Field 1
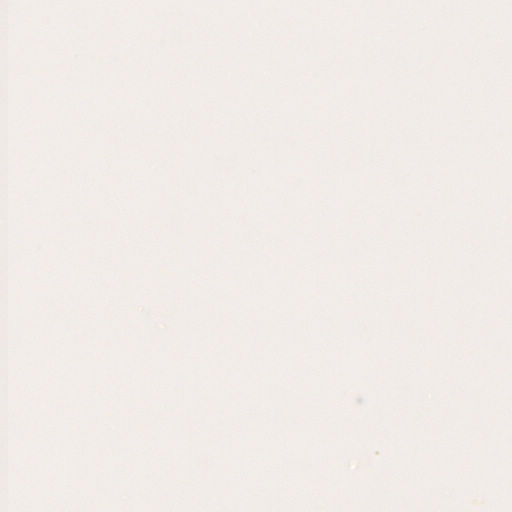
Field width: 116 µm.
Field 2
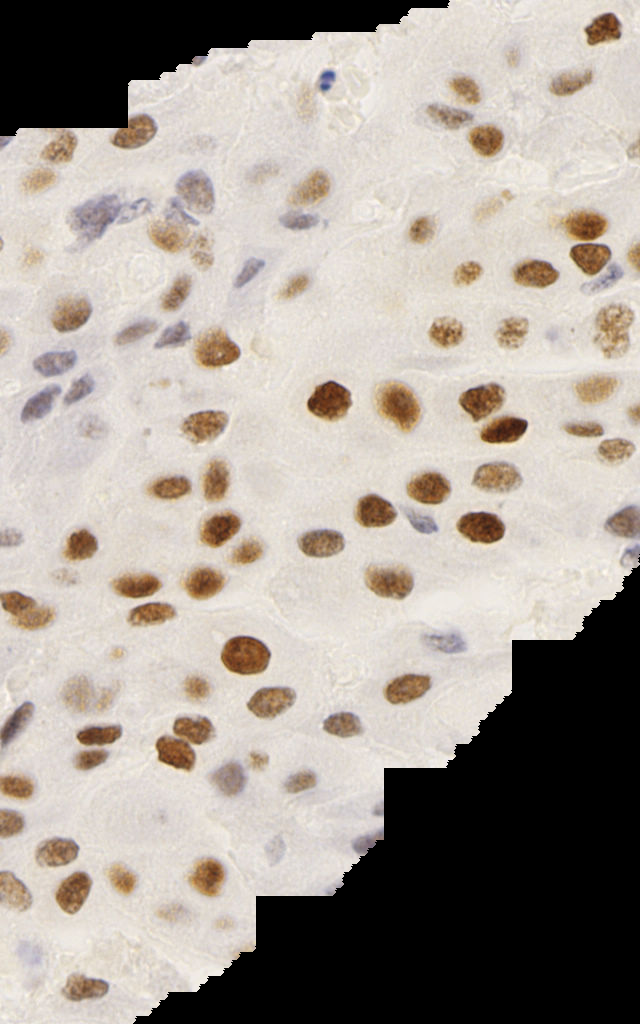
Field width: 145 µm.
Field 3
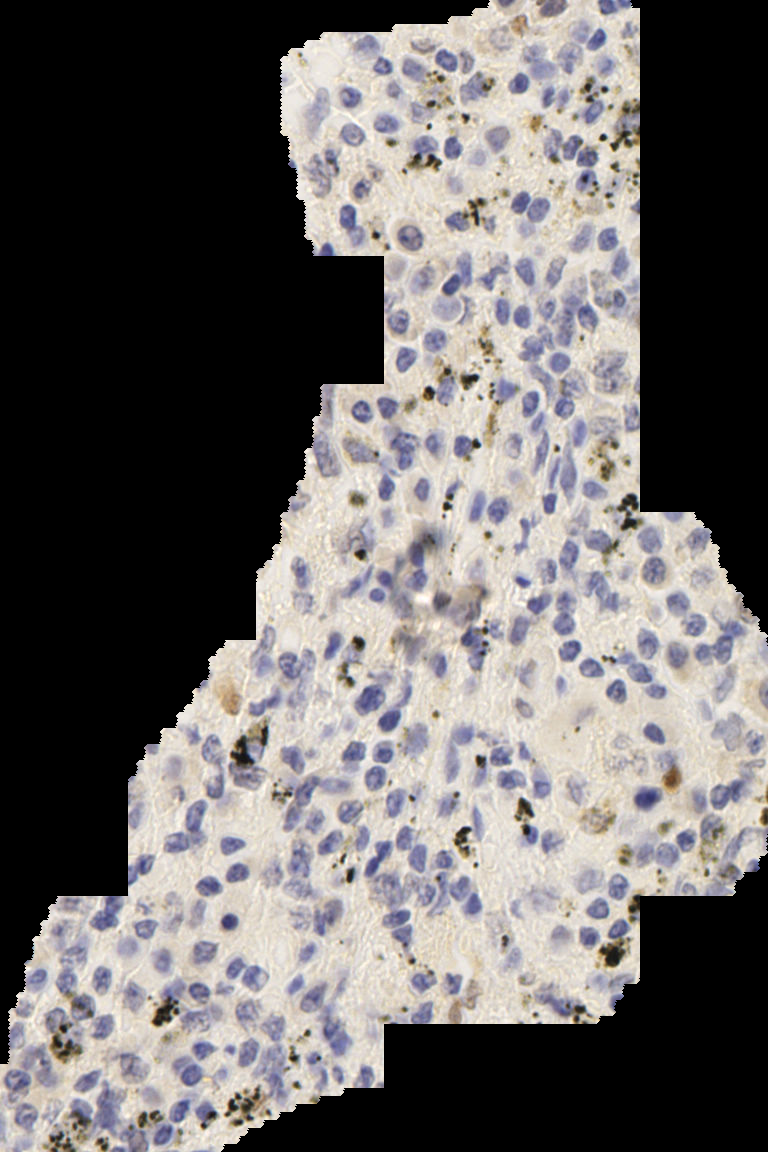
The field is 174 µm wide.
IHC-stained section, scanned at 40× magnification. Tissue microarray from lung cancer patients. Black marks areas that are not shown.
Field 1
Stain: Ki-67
Tissue: background
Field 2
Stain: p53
Tissue: tumor
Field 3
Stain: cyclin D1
Tissue: immune cells